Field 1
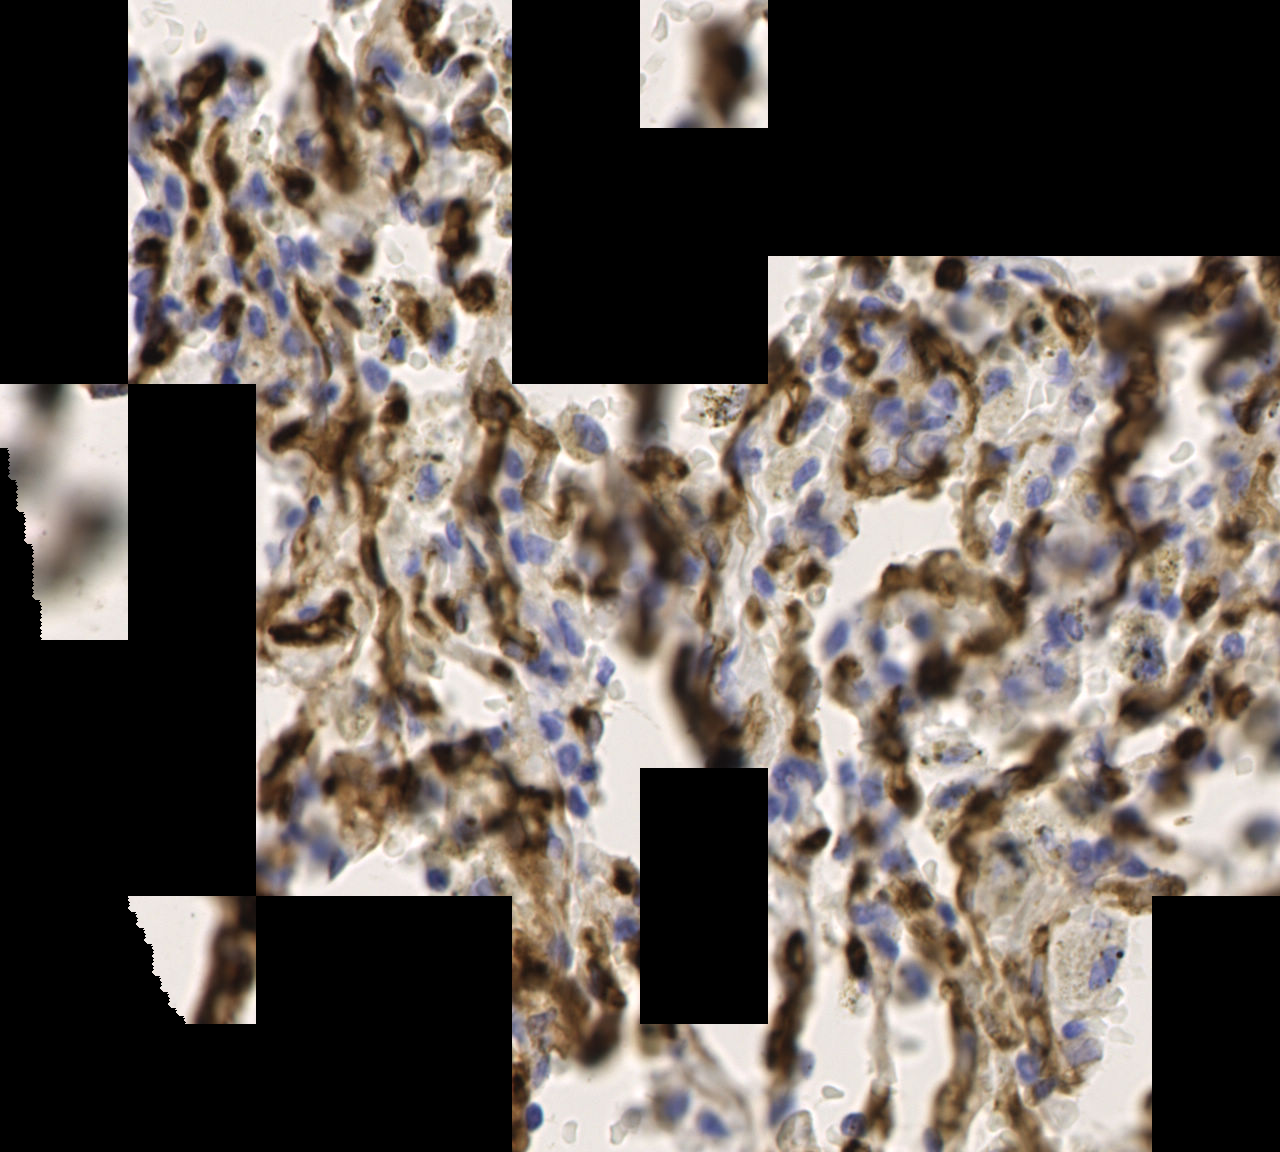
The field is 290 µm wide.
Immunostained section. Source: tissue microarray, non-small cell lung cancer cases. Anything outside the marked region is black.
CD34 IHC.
Tissue type: alveolar tissue.
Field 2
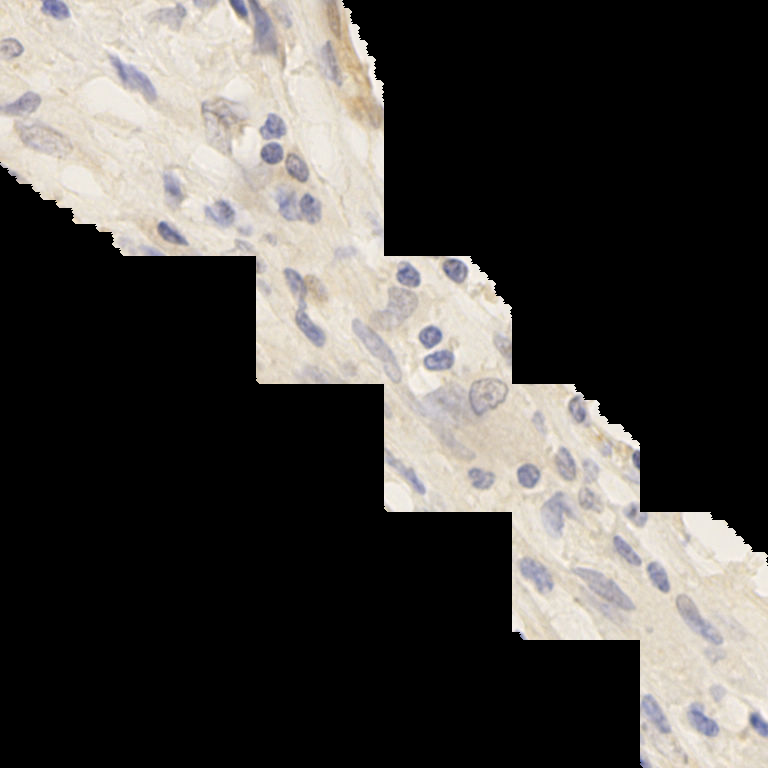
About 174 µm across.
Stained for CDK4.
This field shows stromal tissue.